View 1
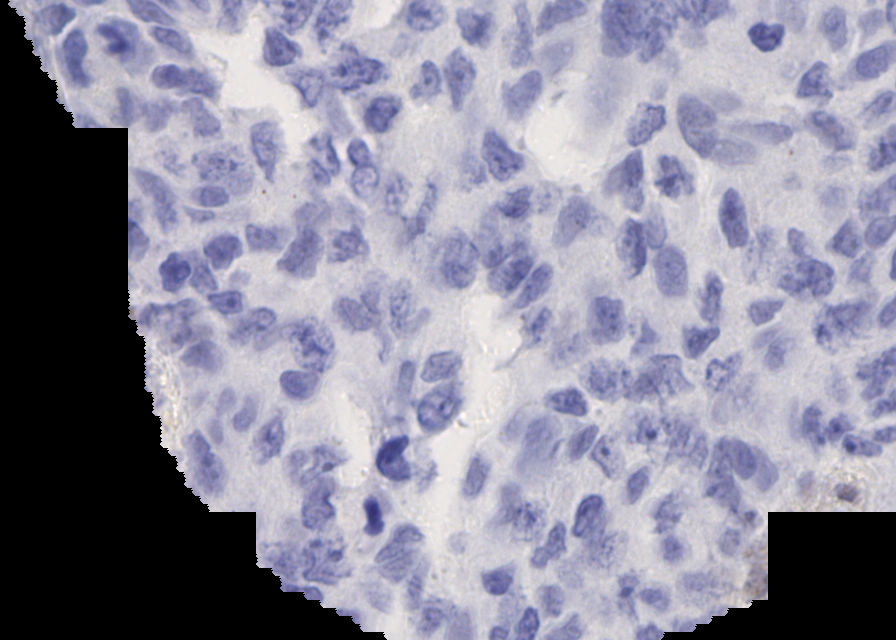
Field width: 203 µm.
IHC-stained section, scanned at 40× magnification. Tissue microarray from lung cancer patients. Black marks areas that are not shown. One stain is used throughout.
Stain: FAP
Tissue: tumor
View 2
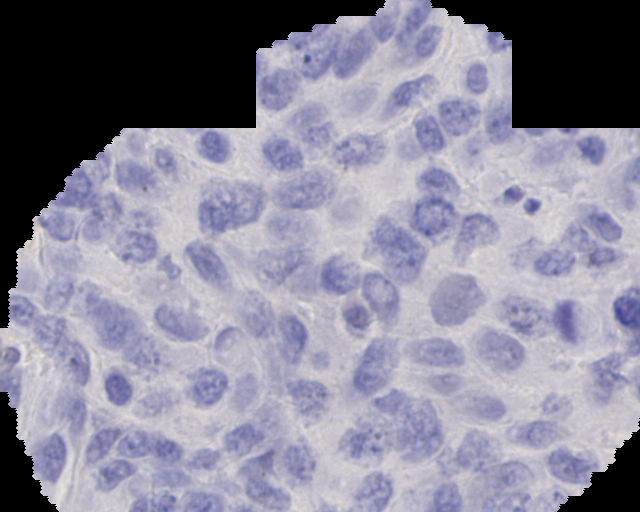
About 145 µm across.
Tissue: tumor